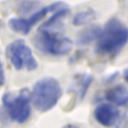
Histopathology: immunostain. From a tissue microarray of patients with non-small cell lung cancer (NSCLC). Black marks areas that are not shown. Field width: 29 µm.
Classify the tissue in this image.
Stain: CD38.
Alveolar tissue.